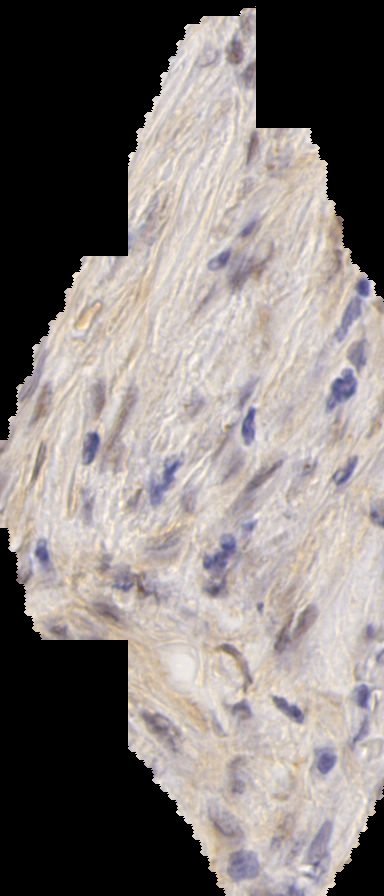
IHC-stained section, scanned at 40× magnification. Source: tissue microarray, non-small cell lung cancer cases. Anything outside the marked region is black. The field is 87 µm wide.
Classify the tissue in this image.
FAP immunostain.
Stromal tissue.